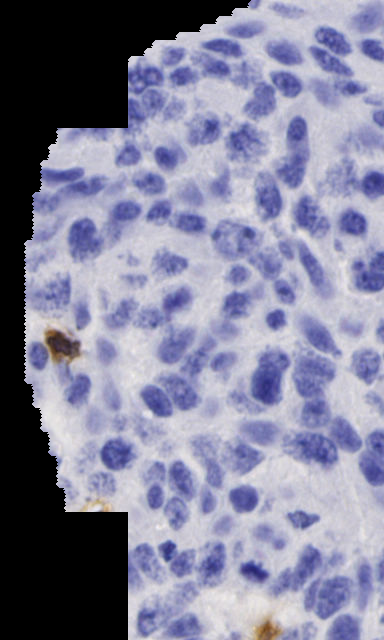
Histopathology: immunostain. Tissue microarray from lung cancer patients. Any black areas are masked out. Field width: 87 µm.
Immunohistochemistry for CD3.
{"tissue": "tumor"}